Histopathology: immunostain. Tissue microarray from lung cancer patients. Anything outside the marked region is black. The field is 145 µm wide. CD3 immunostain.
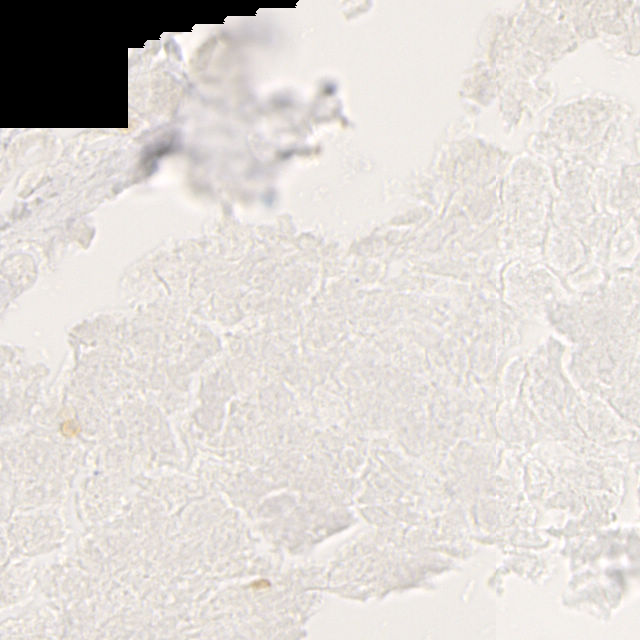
Necrosis.